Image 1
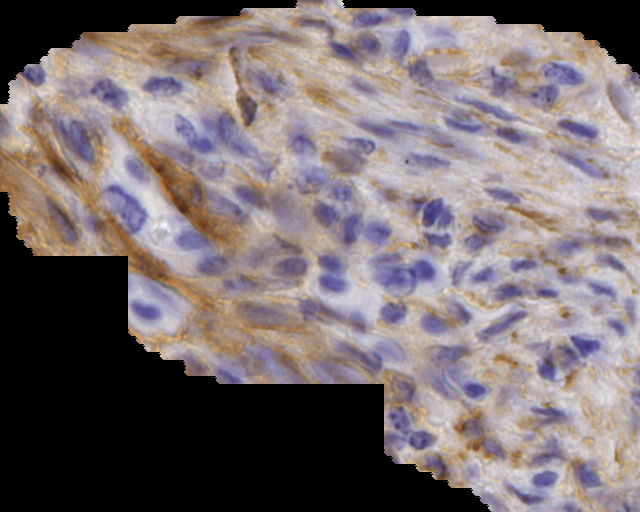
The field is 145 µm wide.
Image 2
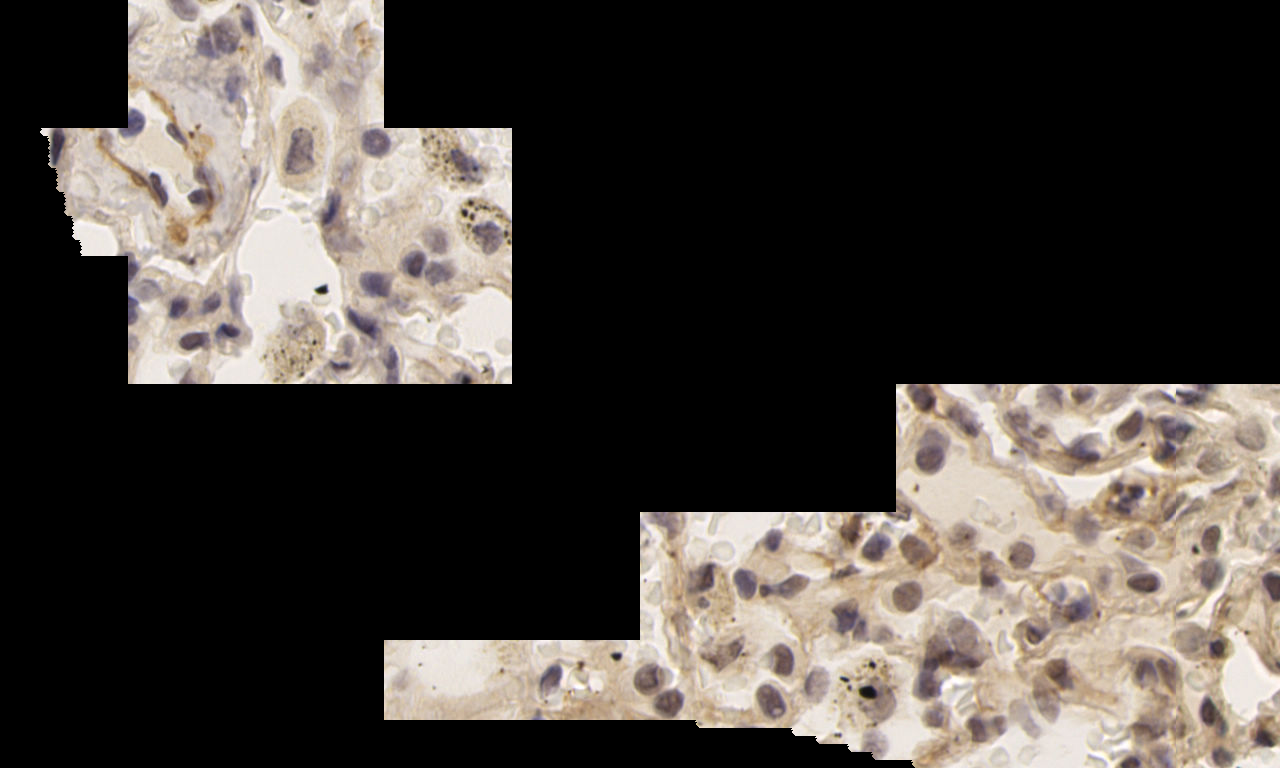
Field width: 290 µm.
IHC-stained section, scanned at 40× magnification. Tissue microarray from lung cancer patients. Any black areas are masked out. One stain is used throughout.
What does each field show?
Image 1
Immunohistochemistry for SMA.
Stroma.
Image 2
Alveoli.